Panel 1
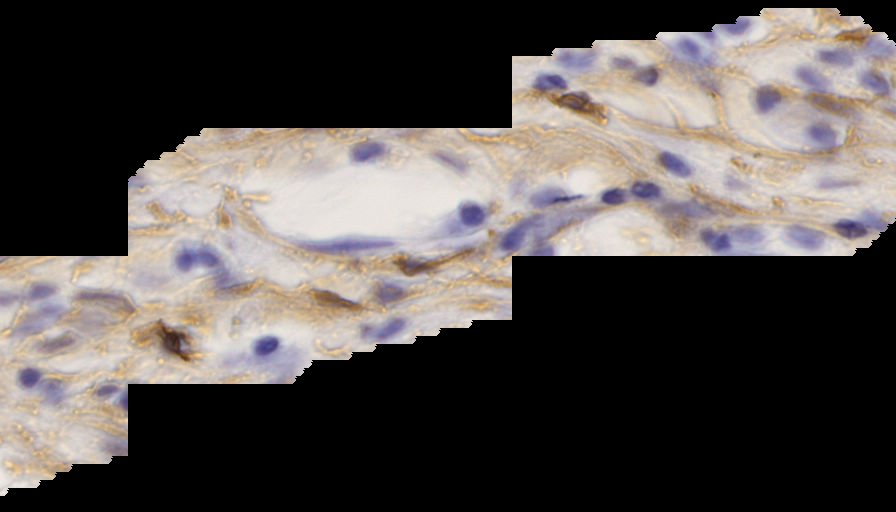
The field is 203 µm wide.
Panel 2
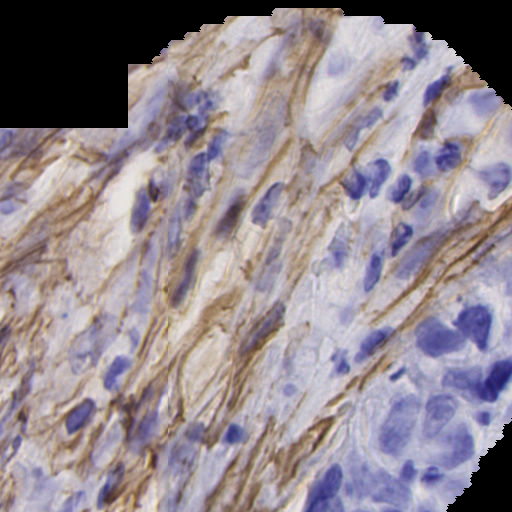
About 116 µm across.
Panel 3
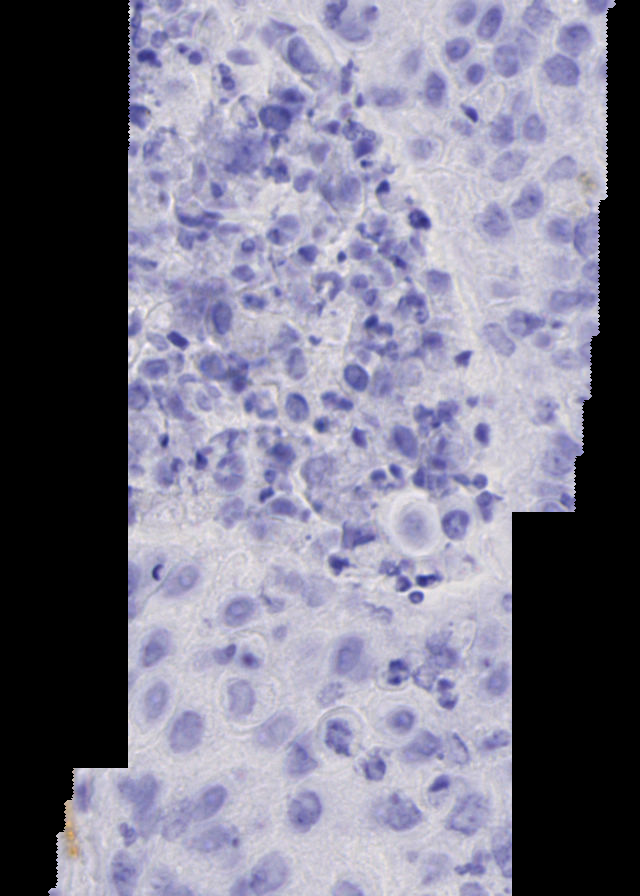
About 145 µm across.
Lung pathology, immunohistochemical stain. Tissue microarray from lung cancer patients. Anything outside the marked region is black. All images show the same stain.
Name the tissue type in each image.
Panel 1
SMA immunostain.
Stroma.
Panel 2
Stroma.
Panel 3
Tumor tissue.